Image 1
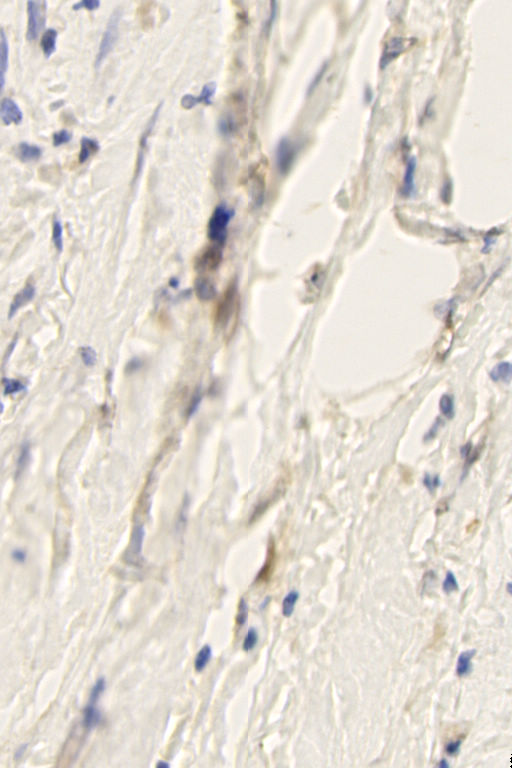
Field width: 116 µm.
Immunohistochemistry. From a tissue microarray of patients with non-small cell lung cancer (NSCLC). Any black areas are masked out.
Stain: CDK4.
The region was marked as stromal tissue.
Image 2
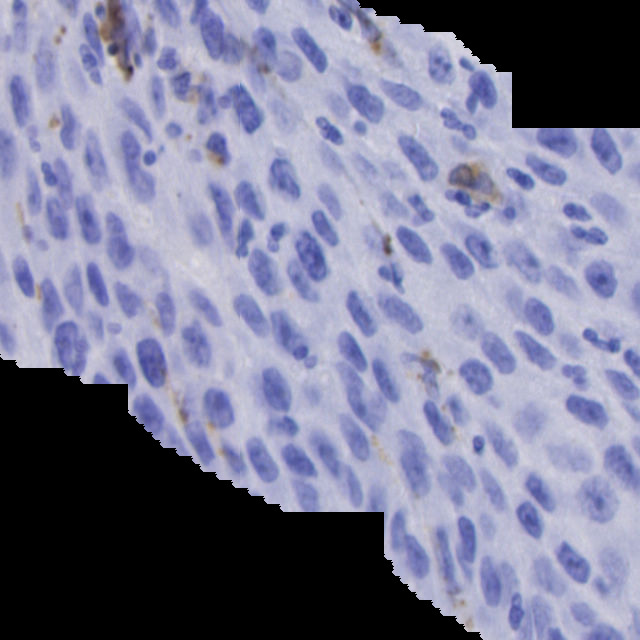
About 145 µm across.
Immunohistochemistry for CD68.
This field shows tumor.